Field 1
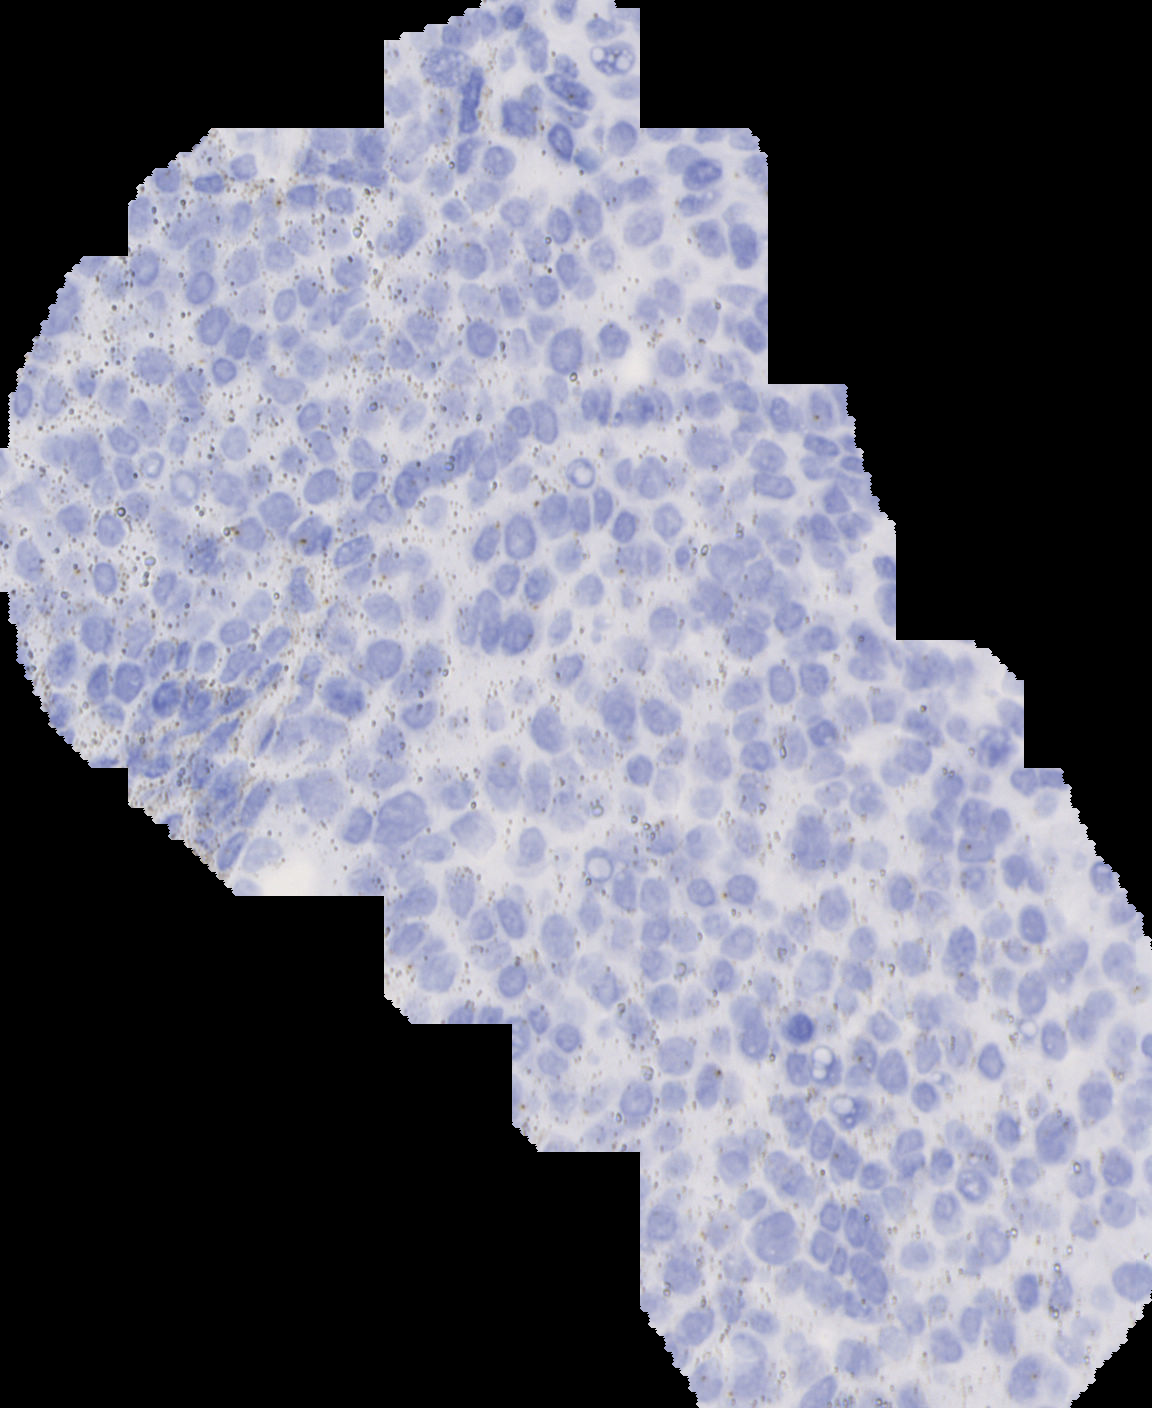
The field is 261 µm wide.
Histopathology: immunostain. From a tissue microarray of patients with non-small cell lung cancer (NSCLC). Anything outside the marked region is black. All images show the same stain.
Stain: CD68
Tissue: tumor
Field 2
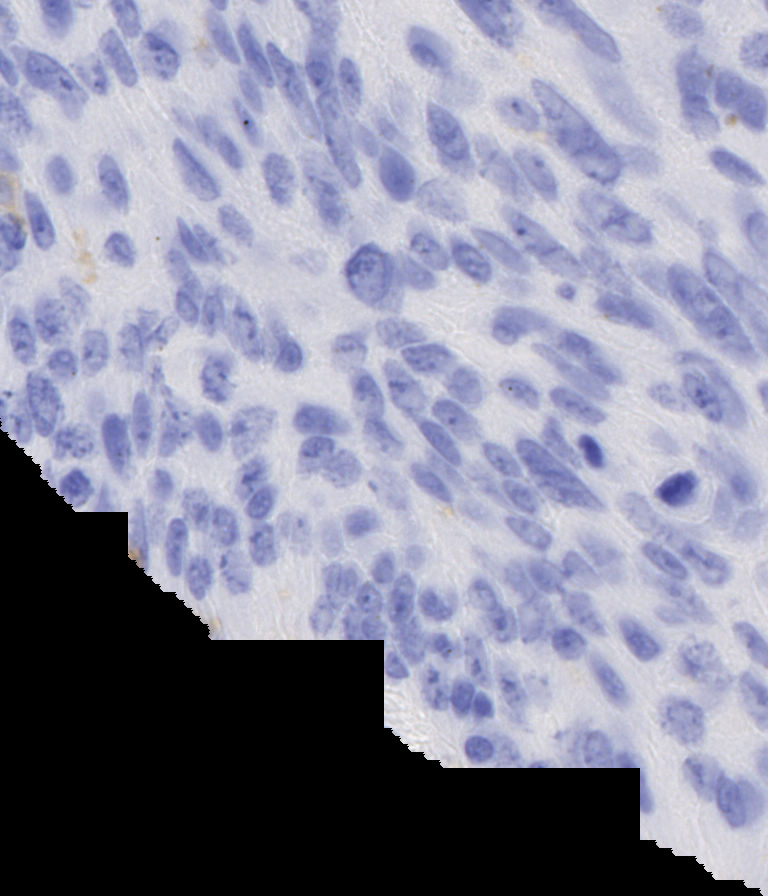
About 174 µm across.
Tissue: tumor